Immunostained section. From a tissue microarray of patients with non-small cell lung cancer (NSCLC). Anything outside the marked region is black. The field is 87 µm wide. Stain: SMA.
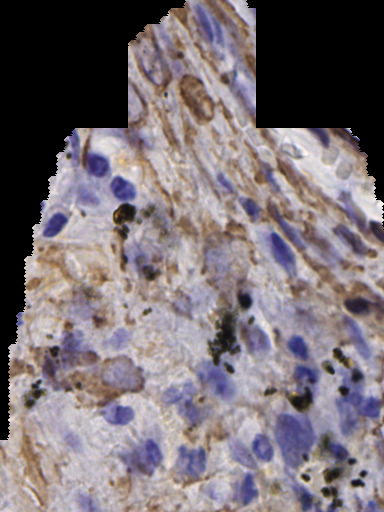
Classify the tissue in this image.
Stromal tissue.